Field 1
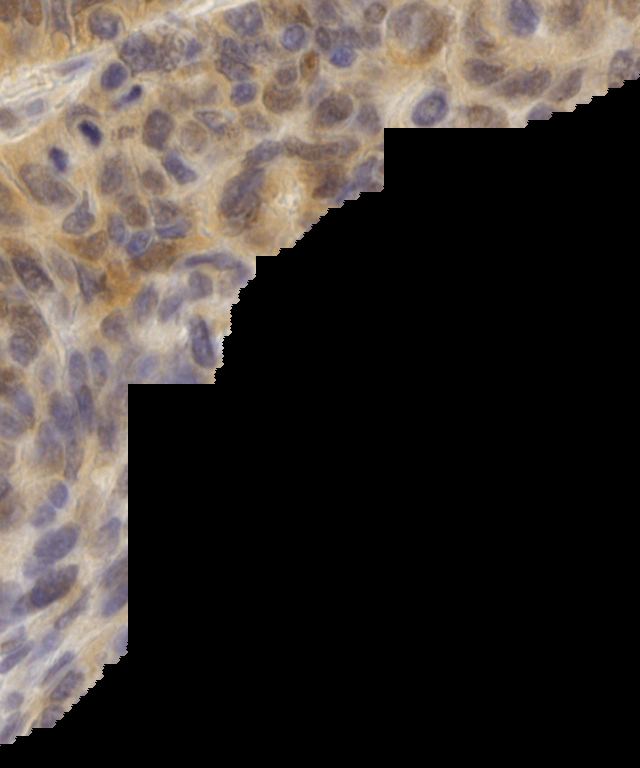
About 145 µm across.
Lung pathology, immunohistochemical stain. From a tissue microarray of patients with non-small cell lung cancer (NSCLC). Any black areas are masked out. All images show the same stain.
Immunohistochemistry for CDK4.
{"tissue": "tumor"}
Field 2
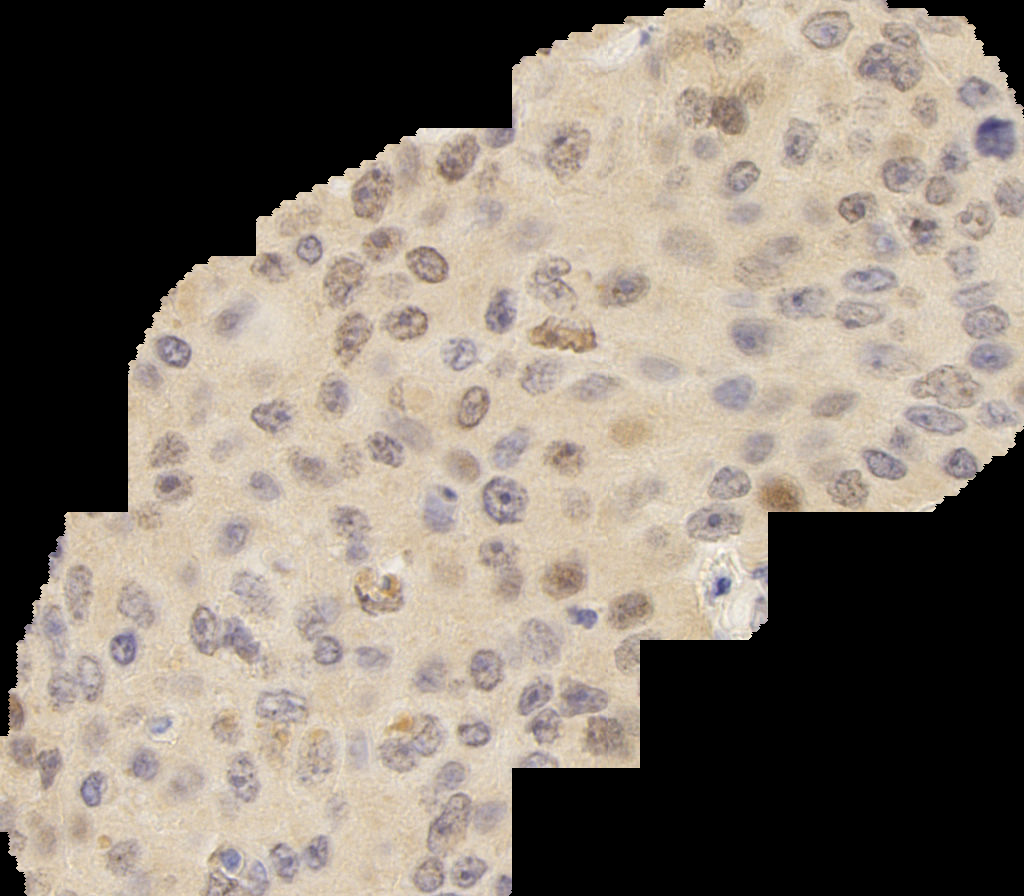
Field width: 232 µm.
{"tissue": "tumor"}
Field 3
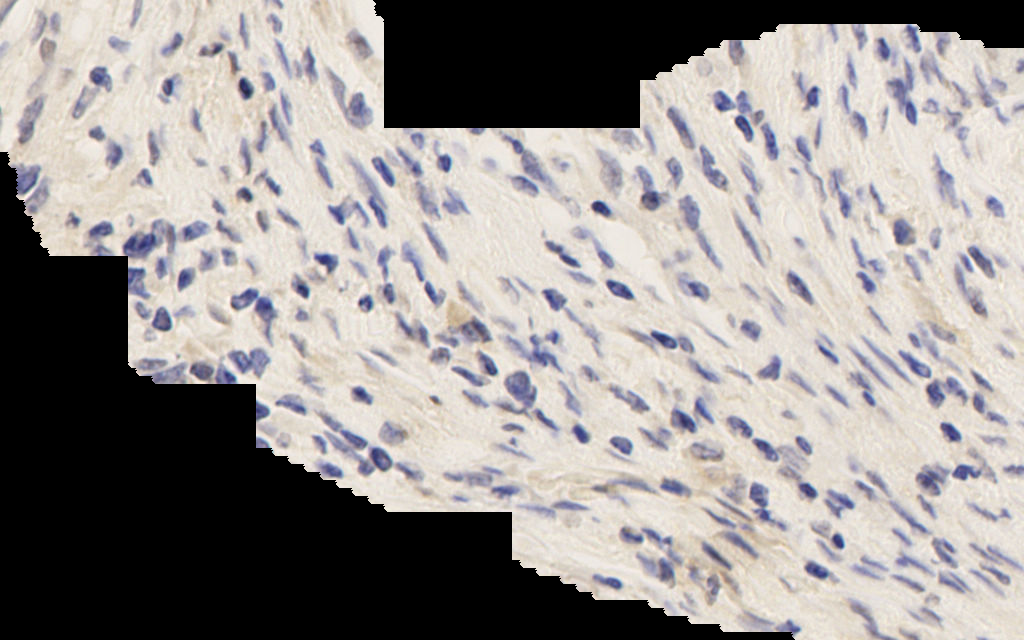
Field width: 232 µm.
{"tissue": "stroma"}